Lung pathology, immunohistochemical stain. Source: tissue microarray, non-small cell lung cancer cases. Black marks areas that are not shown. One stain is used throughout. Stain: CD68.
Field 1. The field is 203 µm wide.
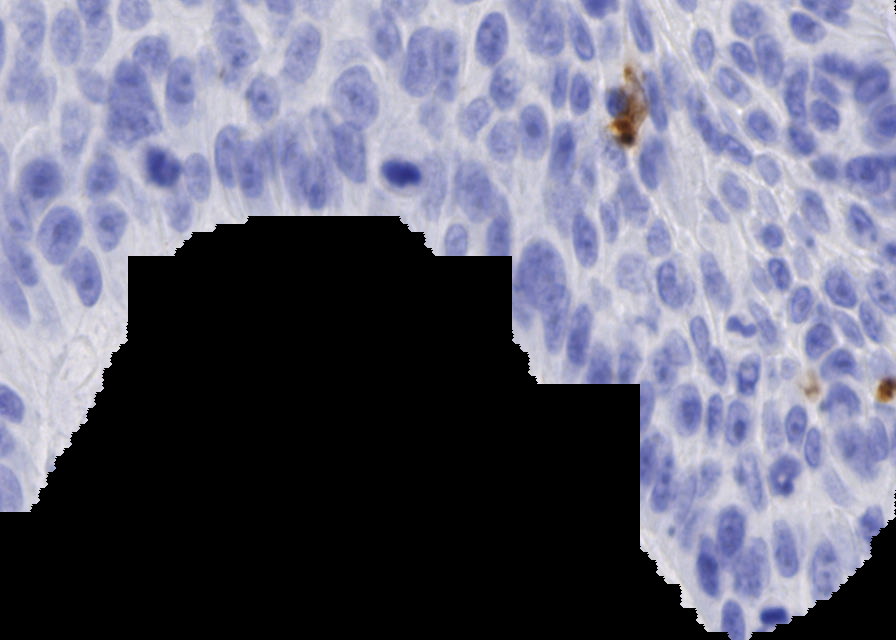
The region was marked as tumor.
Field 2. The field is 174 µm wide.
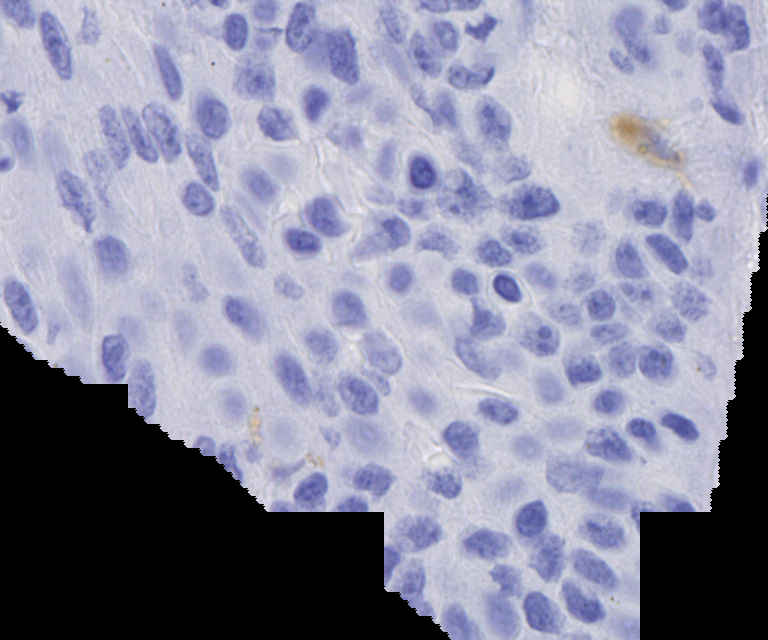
This field shows tumor.
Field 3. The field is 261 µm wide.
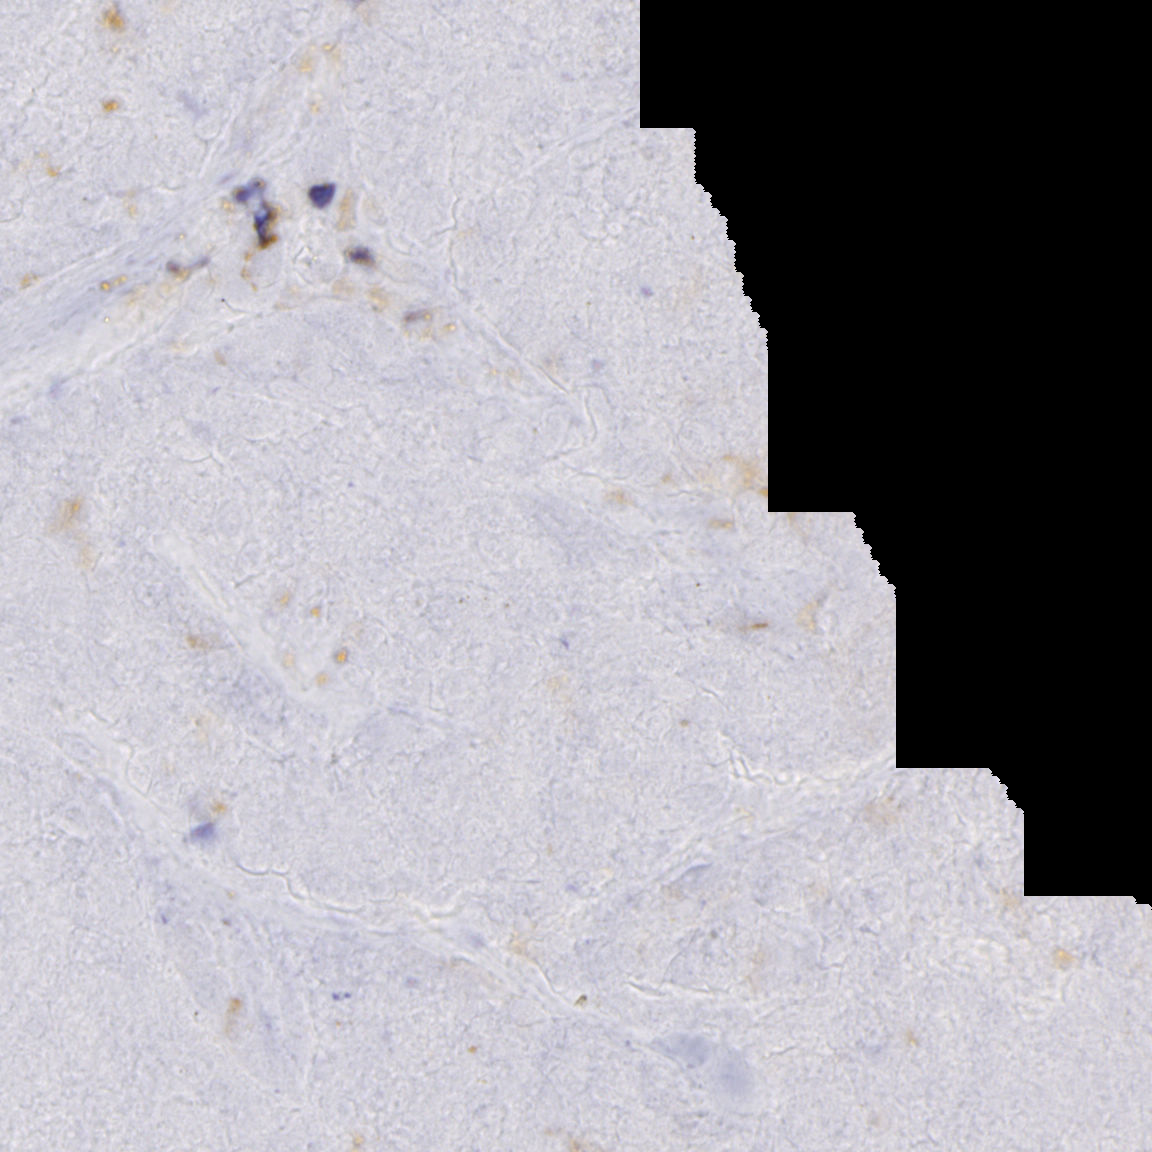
The region was marked as necrotic tissue.